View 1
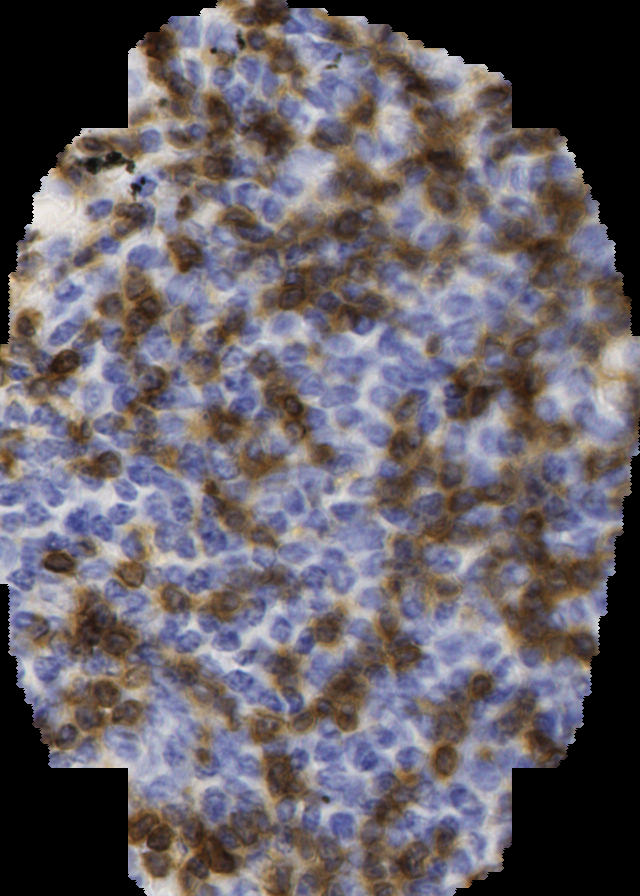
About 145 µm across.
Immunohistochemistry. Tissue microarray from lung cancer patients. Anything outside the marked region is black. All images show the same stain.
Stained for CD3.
Immune cells.
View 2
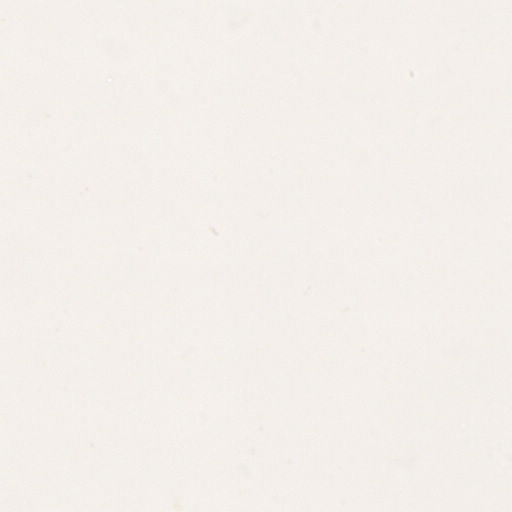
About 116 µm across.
Tissue type: background.
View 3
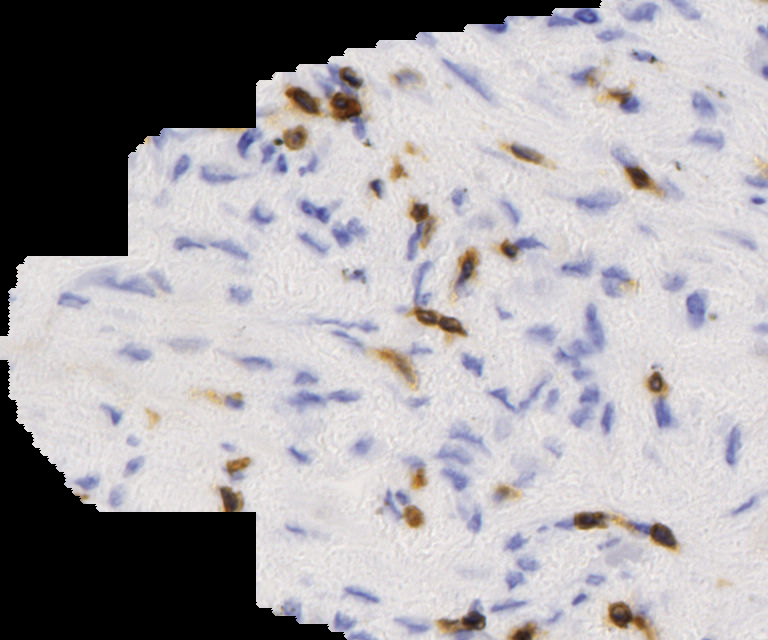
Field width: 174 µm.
Predominantly stroma.
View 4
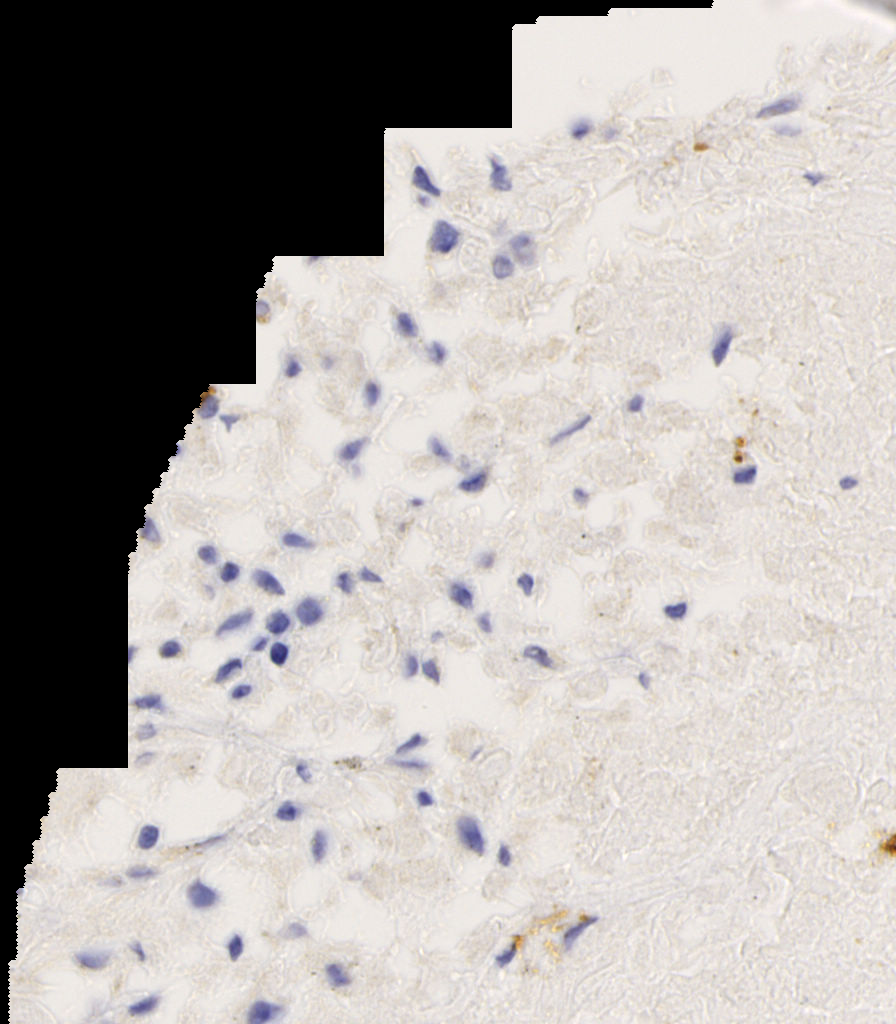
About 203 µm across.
The region was marked as necrotic tissue.